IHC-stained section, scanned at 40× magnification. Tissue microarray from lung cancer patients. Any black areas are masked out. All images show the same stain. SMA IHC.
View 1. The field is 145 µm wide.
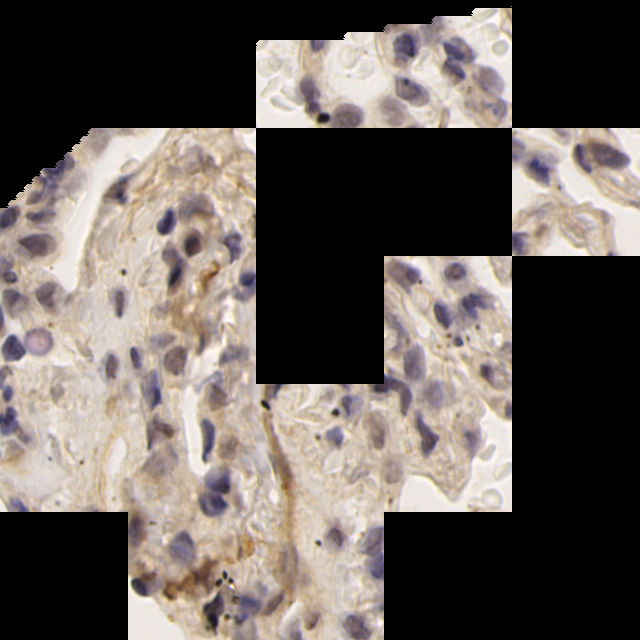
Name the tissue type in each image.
Alveoli.
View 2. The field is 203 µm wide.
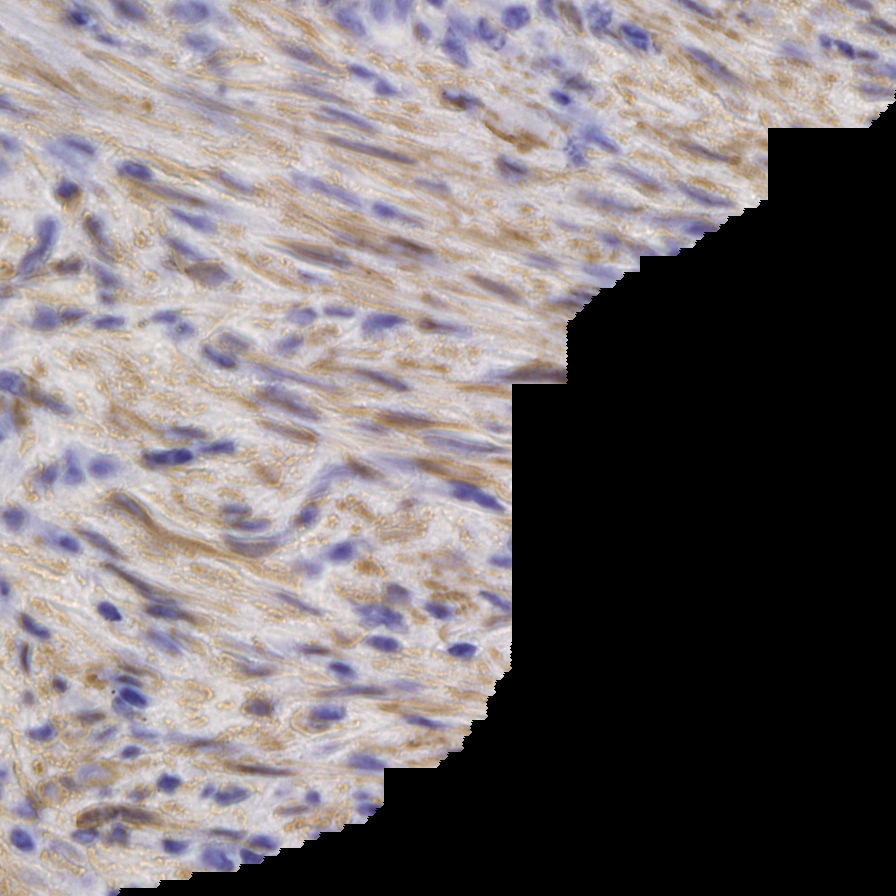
Stromal tissue.